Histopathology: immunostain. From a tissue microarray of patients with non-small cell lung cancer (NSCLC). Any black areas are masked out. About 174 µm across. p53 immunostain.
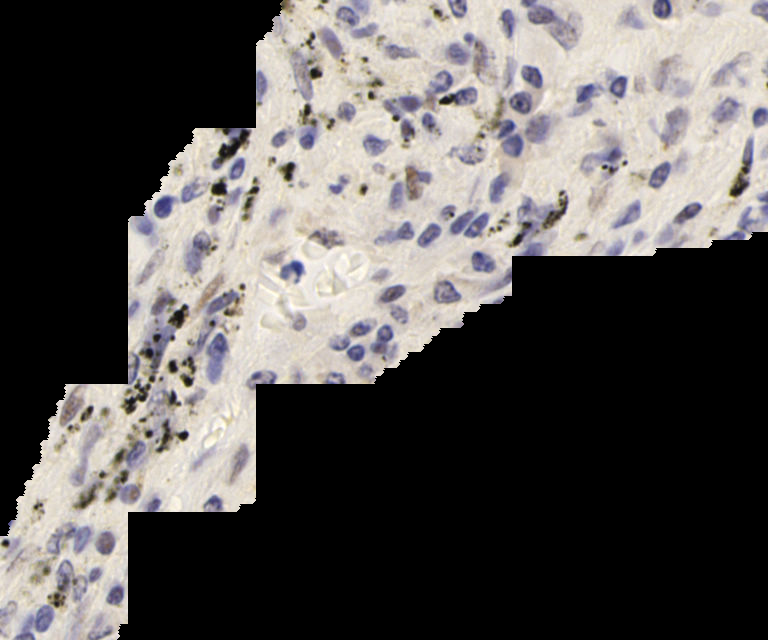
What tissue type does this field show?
Stroma.